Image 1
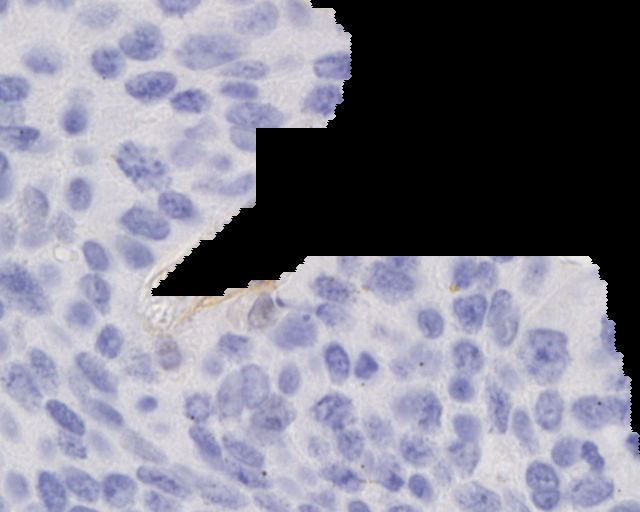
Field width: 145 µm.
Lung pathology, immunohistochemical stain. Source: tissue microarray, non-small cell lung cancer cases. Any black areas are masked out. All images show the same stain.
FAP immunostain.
The field consists mainly of tumor.
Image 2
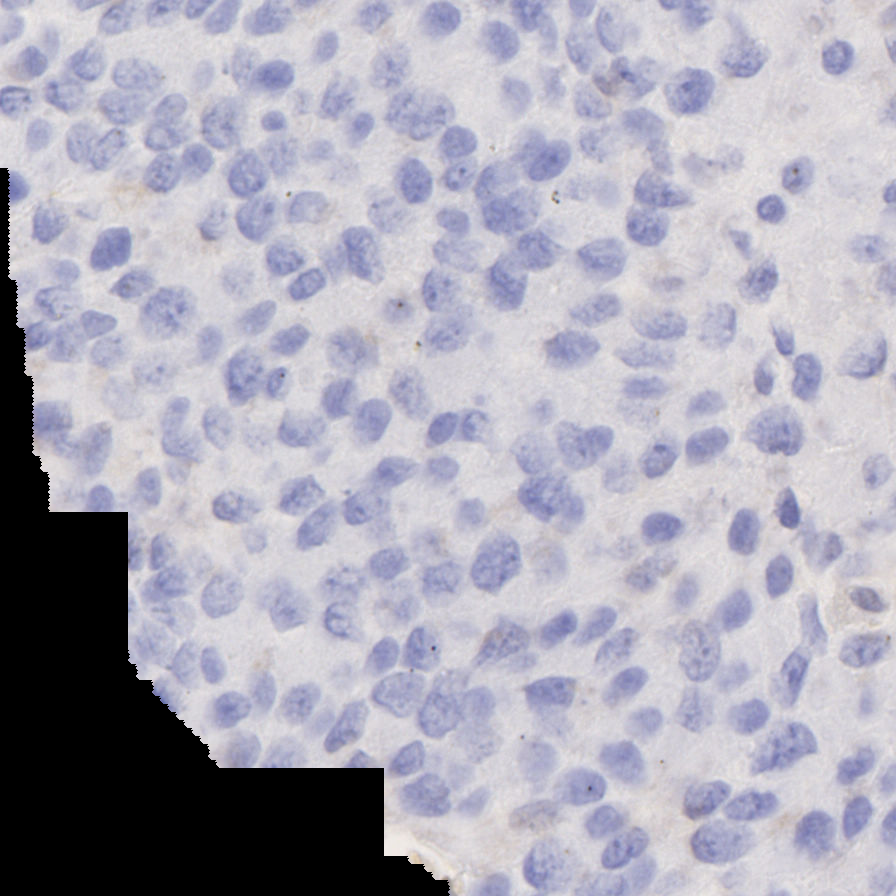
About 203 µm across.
The region was marked as tumor.